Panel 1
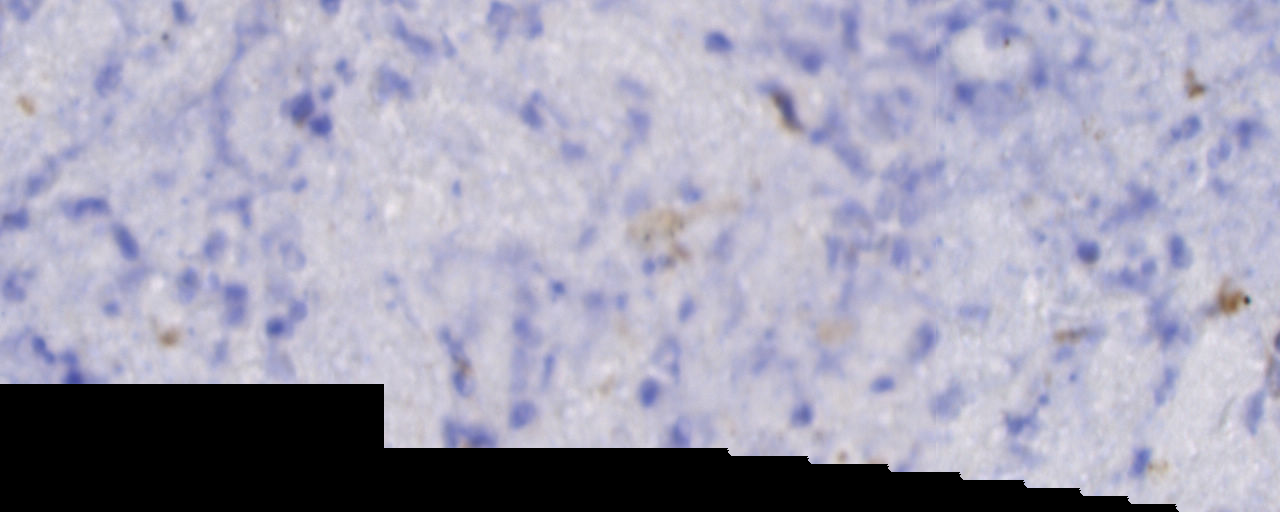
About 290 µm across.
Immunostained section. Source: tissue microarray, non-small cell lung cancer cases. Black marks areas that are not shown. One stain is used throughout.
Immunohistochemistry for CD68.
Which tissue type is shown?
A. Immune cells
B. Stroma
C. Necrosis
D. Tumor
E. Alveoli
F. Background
C. Necrosis
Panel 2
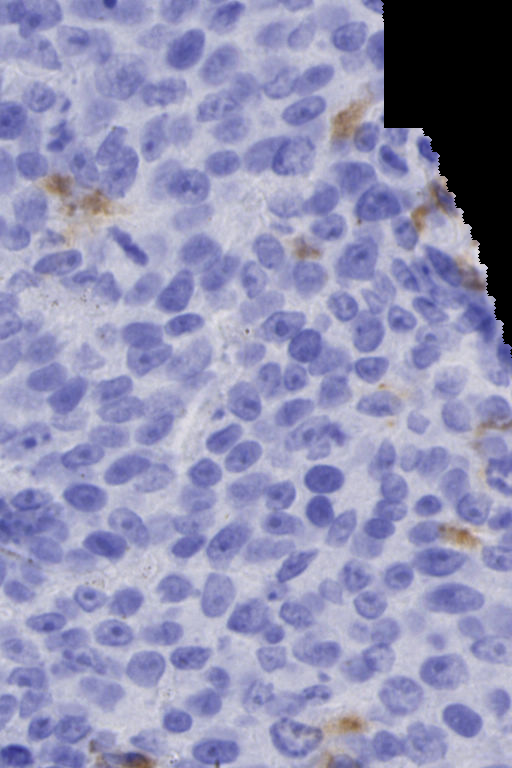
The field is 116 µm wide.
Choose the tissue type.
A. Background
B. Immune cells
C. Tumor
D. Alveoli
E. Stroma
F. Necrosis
C. Tumor